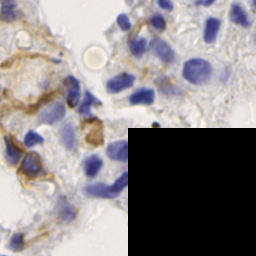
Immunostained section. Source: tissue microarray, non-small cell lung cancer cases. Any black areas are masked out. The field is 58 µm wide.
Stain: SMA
Tissue: alveoli